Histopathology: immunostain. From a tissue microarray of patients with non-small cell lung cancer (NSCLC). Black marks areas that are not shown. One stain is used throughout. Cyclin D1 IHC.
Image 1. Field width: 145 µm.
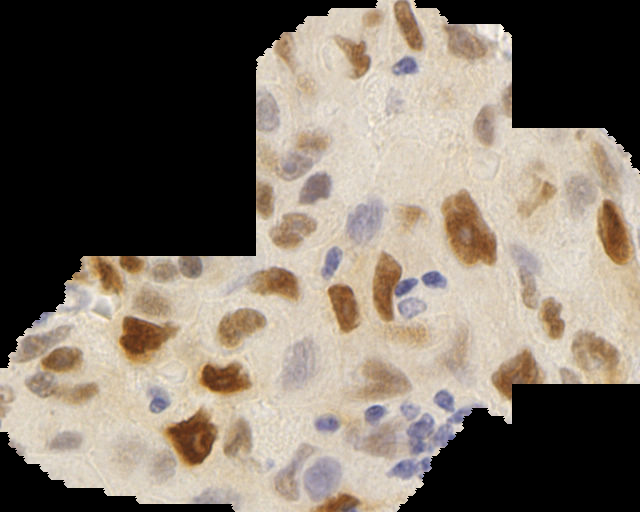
Tumor.
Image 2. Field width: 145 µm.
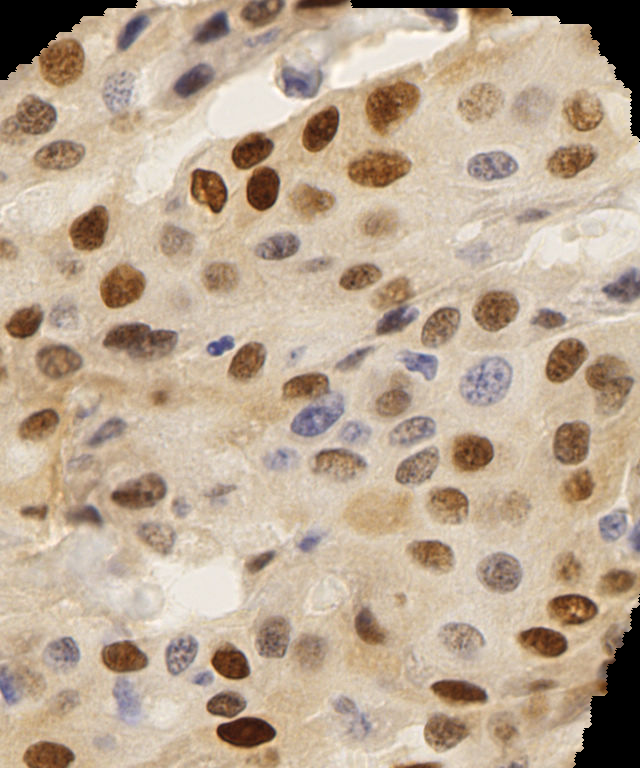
The field consists mainly of tumor.